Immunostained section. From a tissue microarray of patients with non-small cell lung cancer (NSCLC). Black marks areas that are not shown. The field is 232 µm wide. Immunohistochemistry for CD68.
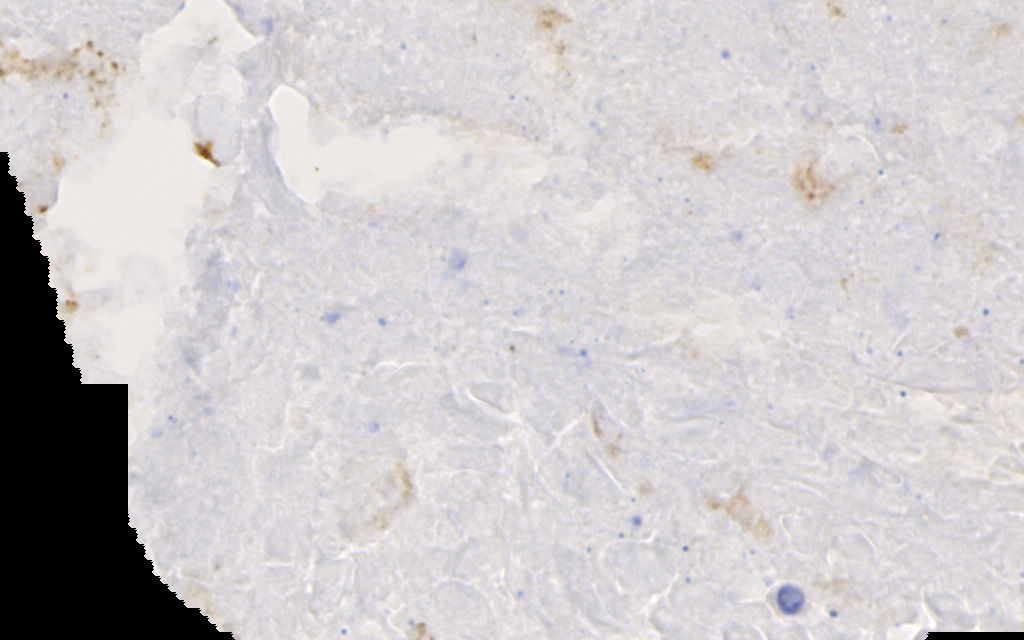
{"tissue": "necrosis"}